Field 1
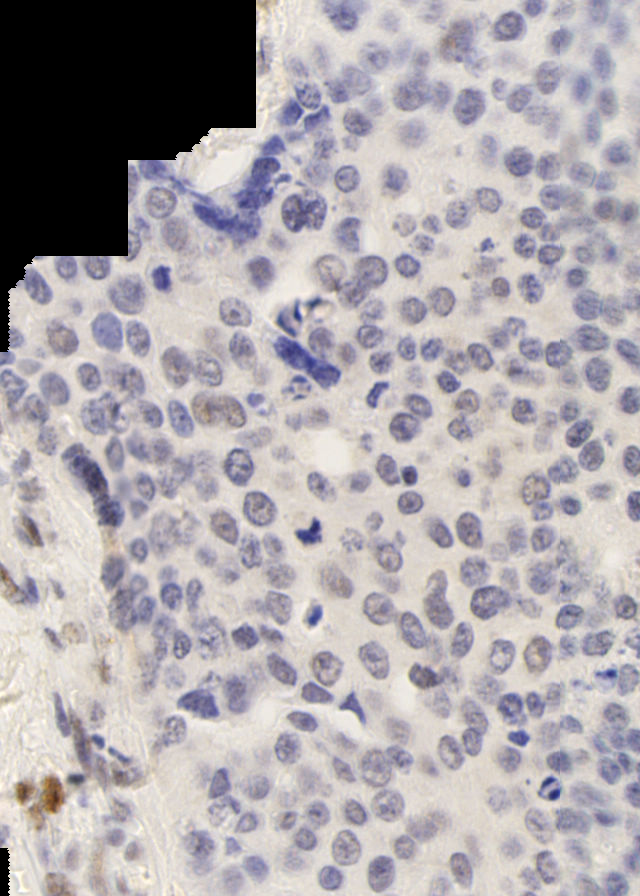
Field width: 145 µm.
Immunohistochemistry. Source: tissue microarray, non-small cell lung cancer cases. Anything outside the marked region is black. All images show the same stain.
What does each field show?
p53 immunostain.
Tumor.
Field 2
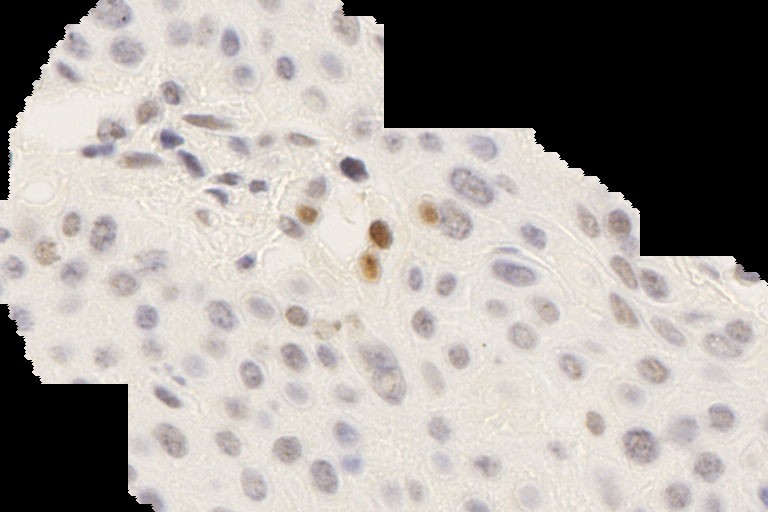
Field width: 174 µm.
Tumor.
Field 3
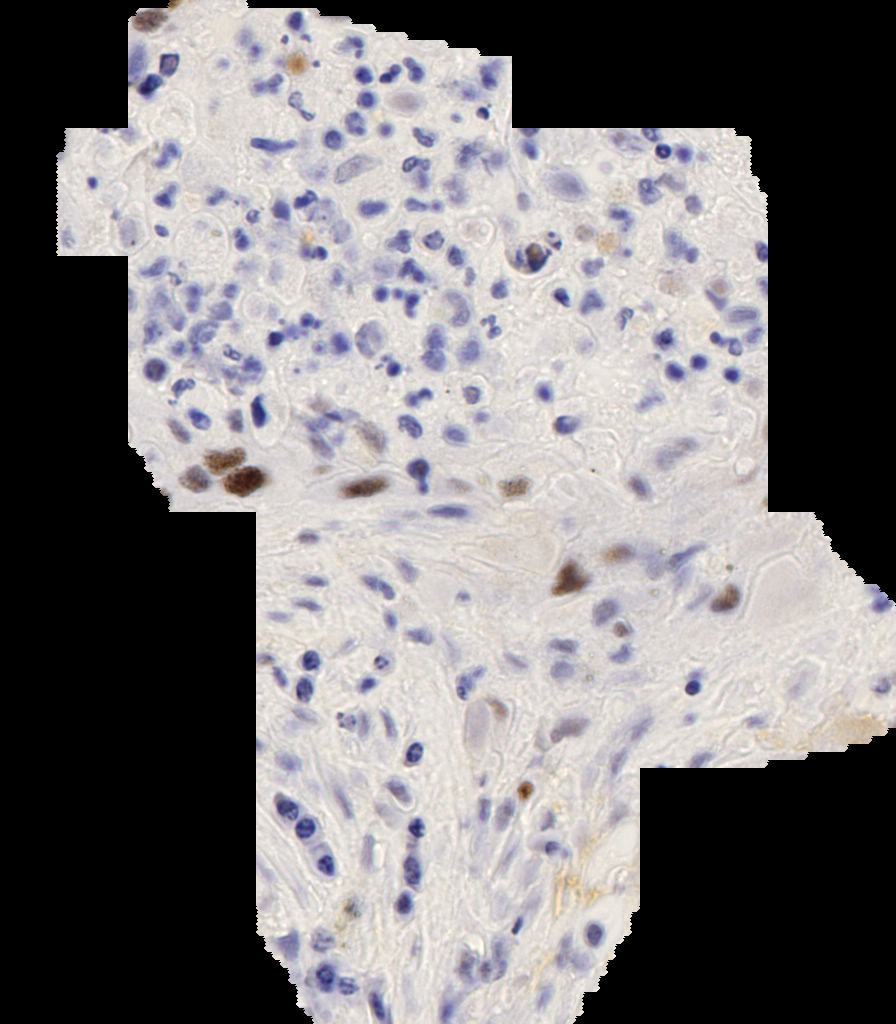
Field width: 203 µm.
Stroma.